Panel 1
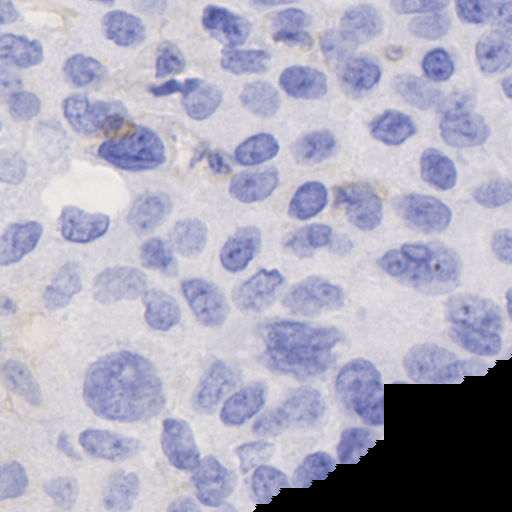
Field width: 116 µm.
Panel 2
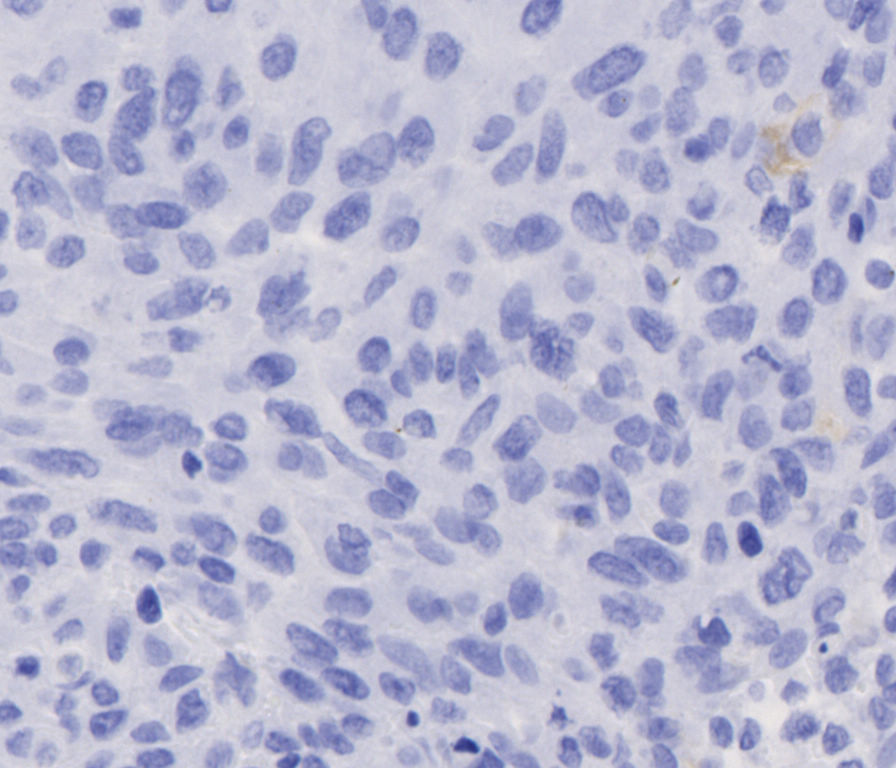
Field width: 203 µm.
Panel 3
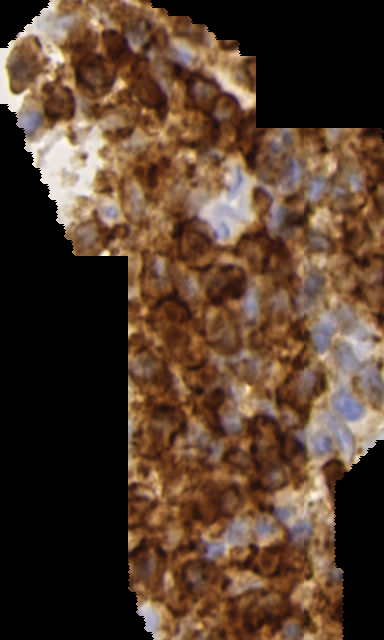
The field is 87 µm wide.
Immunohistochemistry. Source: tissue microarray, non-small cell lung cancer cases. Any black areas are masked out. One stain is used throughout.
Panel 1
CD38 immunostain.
Tumor tissue.
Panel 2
The region was marked as tumor tissue.
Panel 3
This field shows immune cells.